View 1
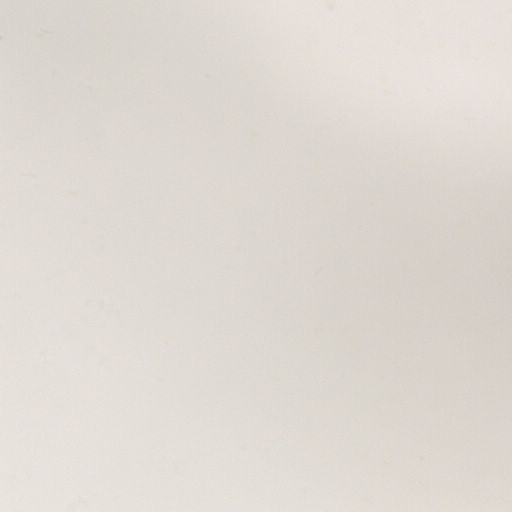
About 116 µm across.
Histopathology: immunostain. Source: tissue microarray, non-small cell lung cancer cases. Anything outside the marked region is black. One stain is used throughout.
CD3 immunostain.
{"tissue": "background"}
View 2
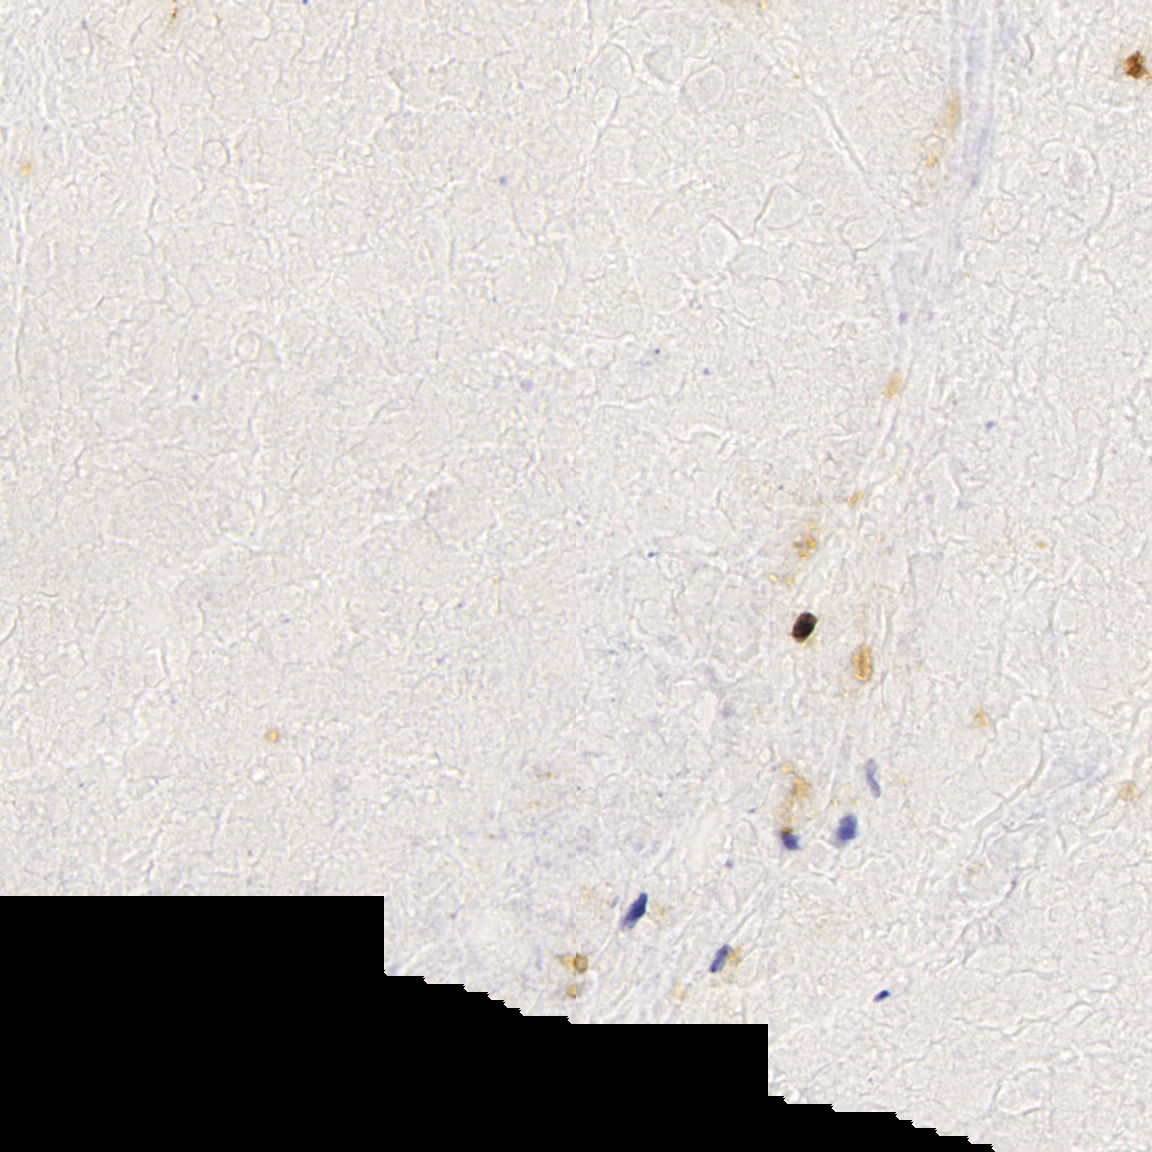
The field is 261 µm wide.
{"tissue": "necrosis"}
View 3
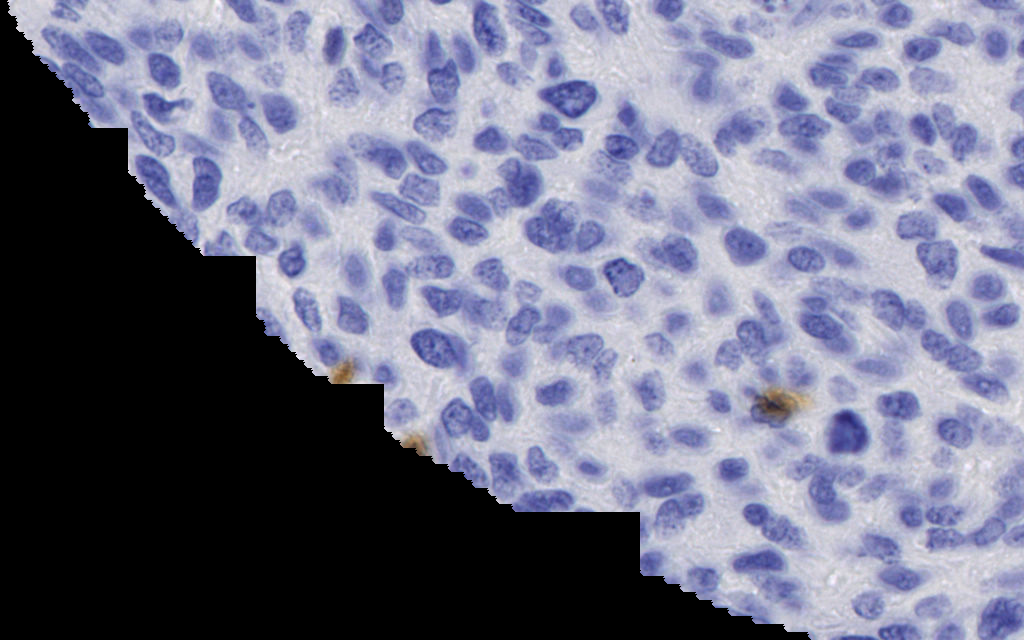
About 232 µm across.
{"tissue": "tumor"}